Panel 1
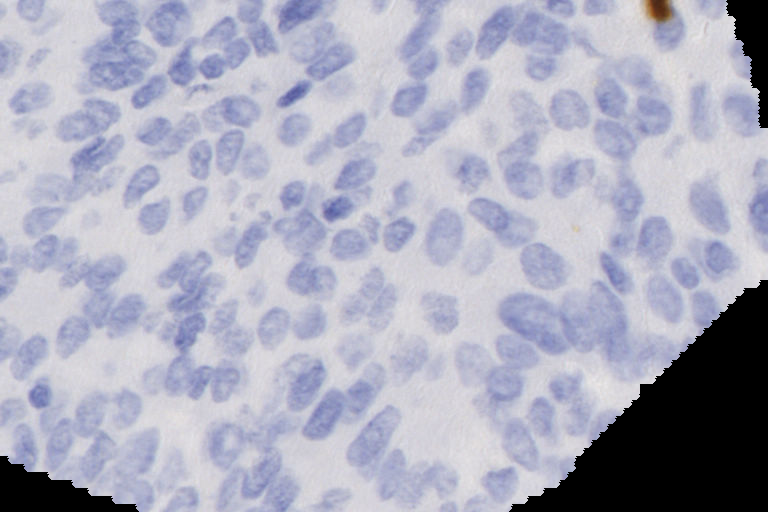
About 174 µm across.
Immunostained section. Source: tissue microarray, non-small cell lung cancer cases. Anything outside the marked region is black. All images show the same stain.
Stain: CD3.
{"tissue": "tumor"}
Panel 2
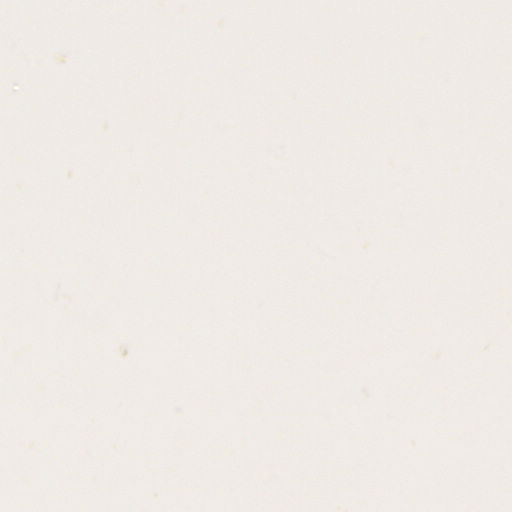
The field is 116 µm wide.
{"tissue": "background"}